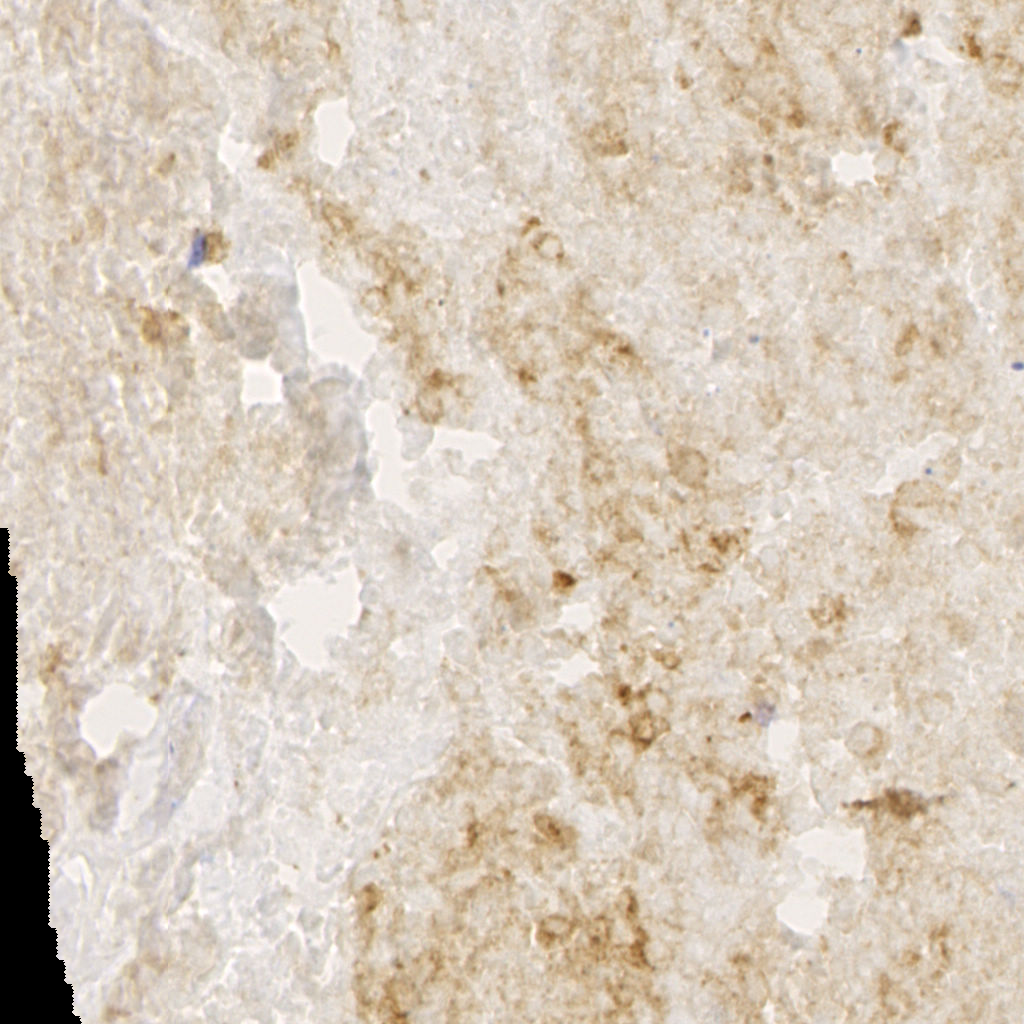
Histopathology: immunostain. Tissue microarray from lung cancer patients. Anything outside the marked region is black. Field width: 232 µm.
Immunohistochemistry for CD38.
This field shows necrotic tissue.